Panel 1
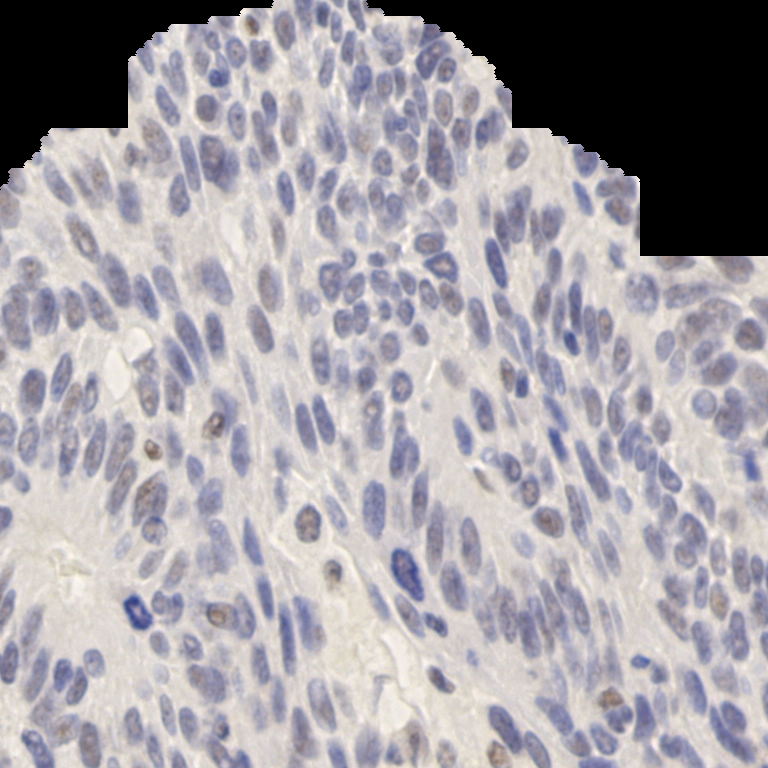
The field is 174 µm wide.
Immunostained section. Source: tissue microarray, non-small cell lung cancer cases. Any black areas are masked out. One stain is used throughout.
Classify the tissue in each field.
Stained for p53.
Tumor cells.
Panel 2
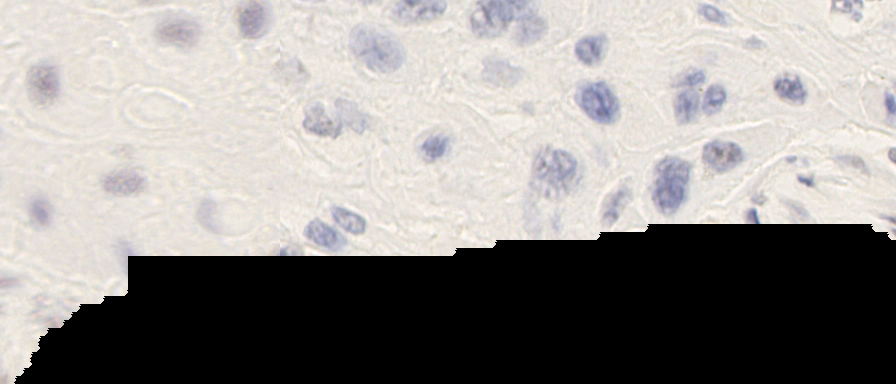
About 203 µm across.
Tumor cells.
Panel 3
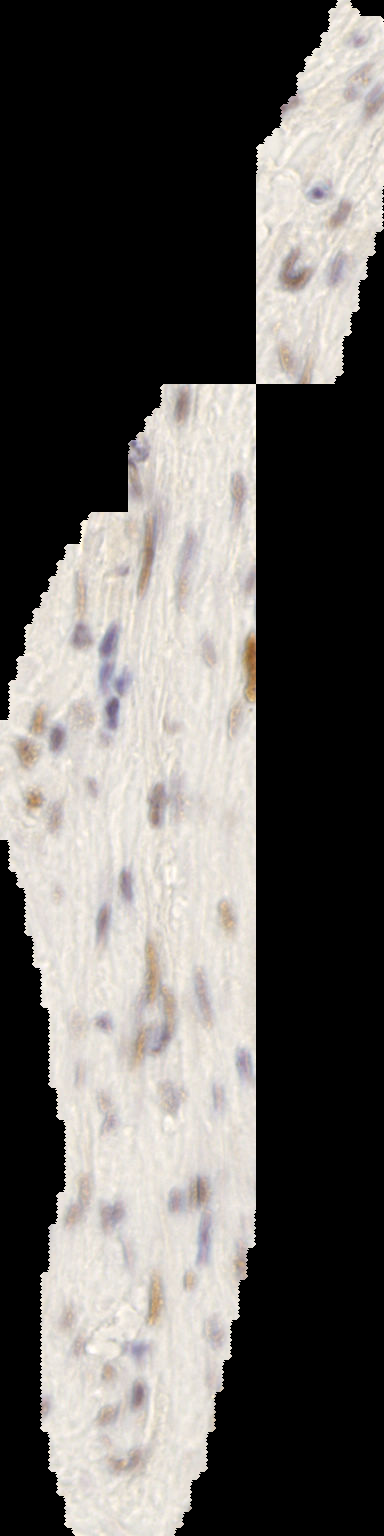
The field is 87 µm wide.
Stroma.
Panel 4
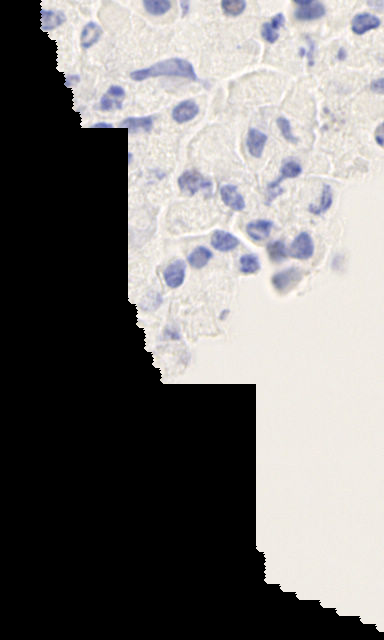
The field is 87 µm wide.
Stroma.